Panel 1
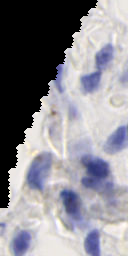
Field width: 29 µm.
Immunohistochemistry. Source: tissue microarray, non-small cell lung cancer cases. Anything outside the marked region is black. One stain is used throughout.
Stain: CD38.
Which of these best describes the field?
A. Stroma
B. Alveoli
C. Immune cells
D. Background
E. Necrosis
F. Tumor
B. Alveoli
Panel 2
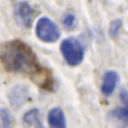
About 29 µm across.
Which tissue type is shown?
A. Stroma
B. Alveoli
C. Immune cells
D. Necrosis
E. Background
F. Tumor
B. Alveoli